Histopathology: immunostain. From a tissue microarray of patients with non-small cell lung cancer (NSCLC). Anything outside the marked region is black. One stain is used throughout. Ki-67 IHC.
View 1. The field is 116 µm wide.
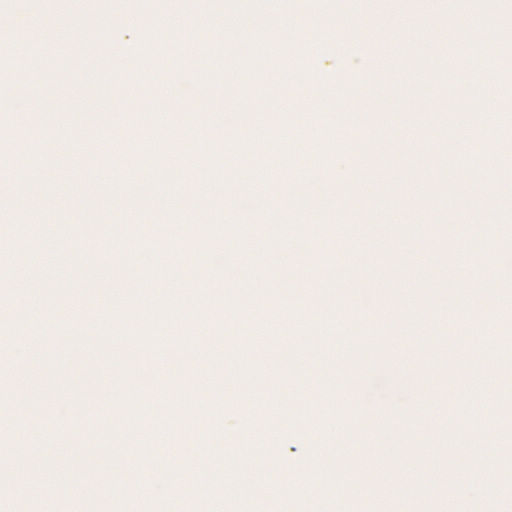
Tissue type: background.
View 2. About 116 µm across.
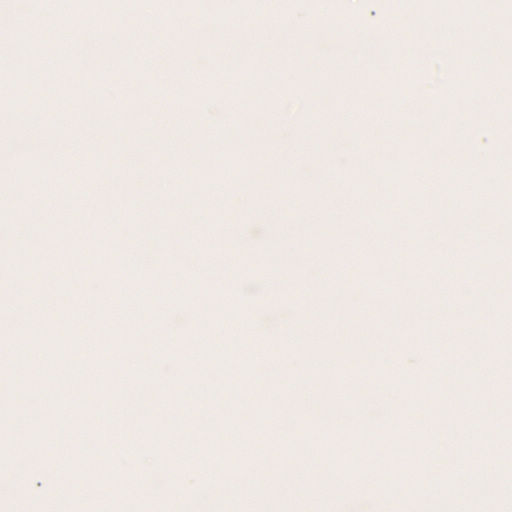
Tissue type: background.